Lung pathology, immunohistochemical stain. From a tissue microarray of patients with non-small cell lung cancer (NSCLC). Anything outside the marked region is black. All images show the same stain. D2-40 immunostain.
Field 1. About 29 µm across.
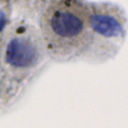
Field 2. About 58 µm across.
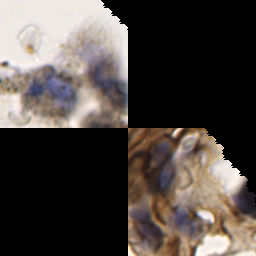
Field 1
Alveolar tissue.
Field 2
Tissue type: alveolar tissue.